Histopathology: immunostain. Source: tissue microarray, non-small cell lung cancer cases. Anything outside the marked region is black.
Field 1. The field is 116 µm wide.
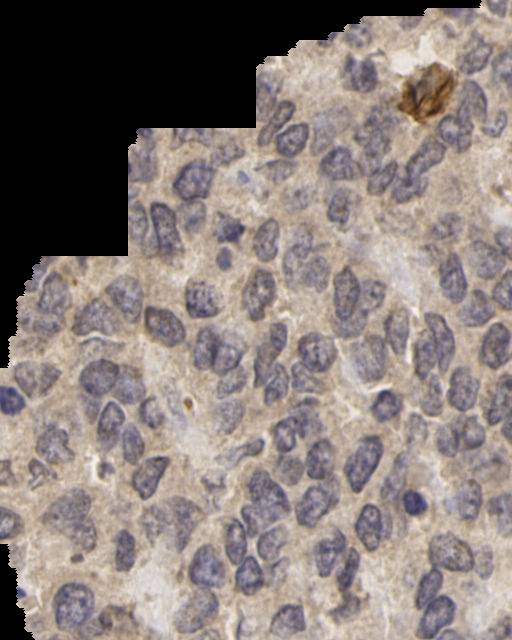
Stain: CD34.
Tumor.
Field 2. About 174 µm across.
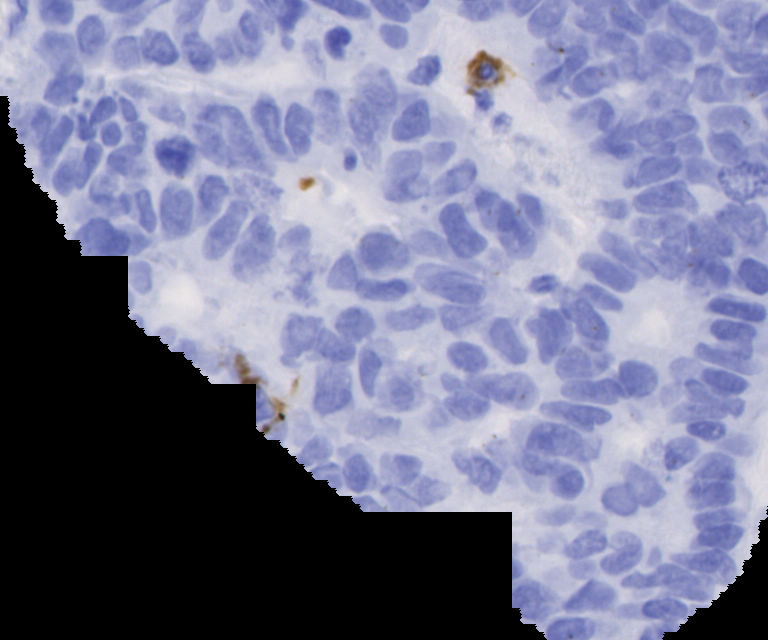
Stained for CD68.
This field shows tumor.